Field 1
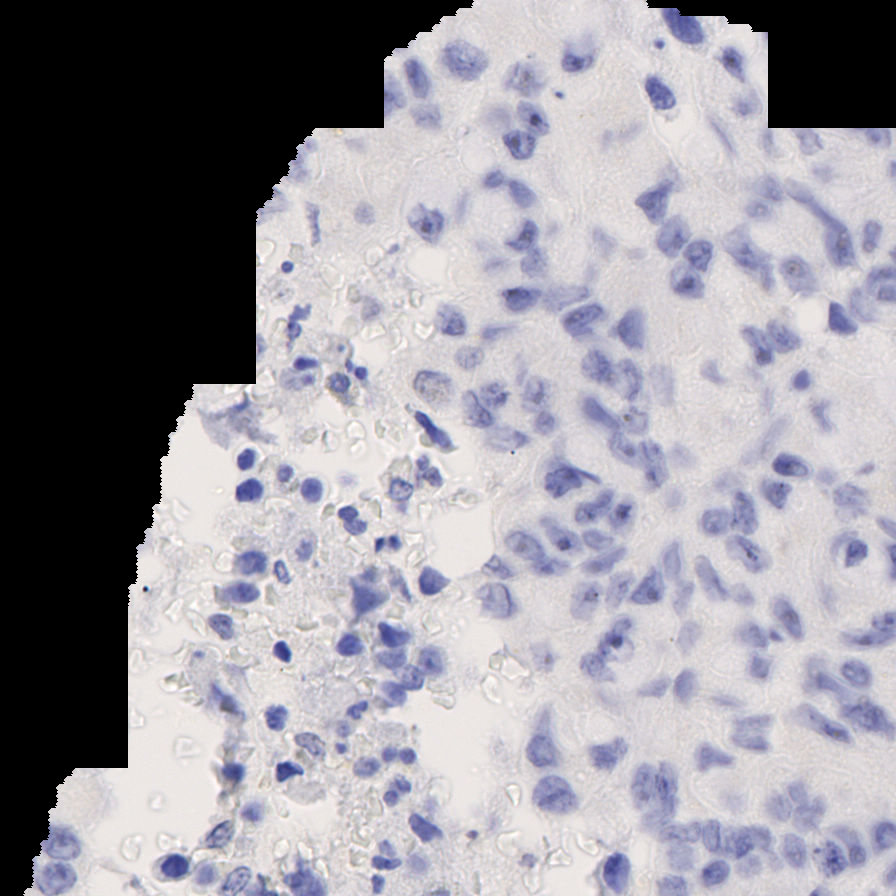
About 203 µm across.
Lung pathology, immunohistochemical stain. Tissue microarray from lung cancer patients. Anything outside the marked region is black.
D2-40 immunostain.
{"tissue": "tumor"}
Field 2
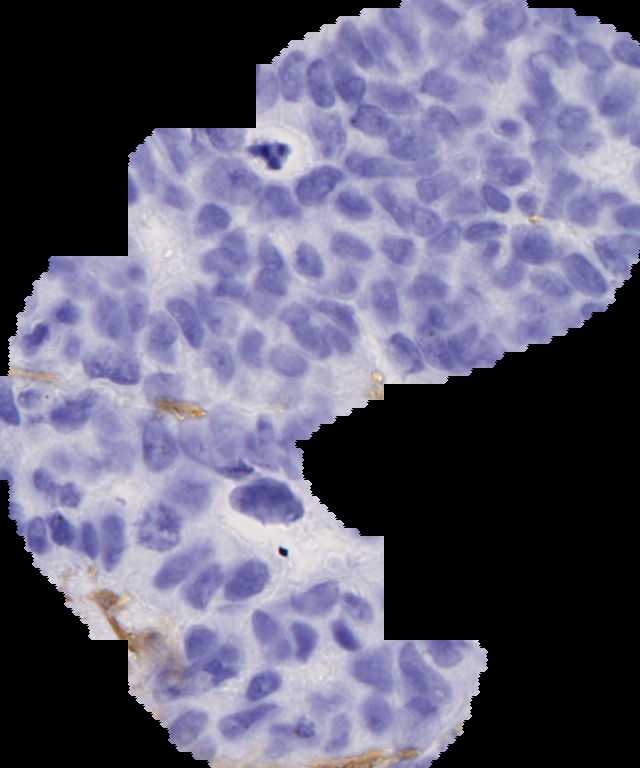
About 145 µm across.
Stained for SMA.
{"tissue": "tumor"}
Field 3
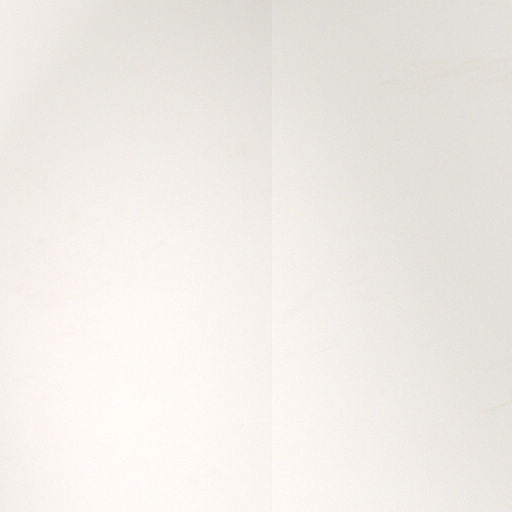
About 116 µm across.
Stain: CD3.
{"tissue": "background"}
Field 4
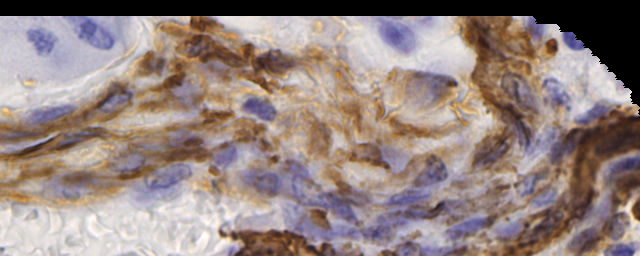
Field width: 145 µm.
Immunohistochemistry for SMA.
{"tissue": "stroma"}